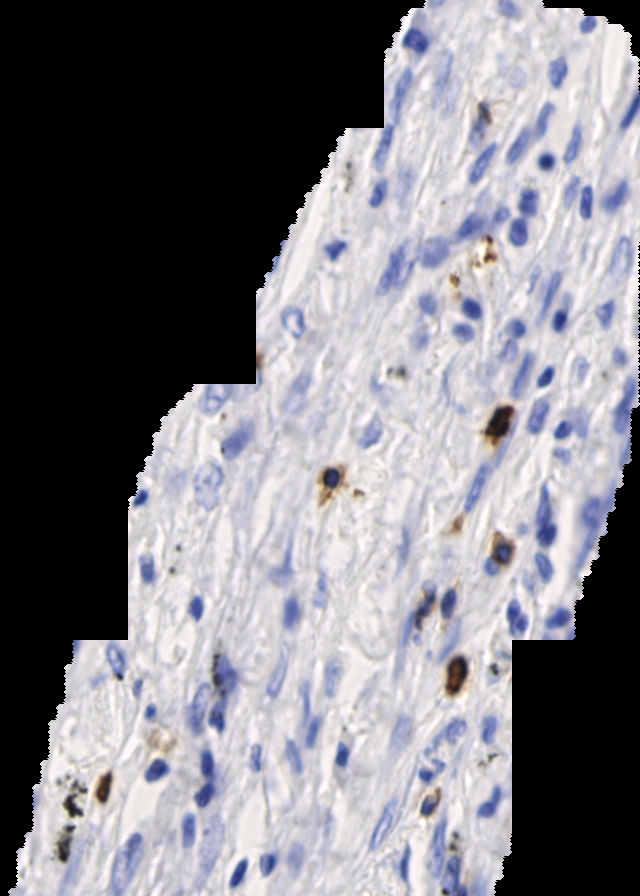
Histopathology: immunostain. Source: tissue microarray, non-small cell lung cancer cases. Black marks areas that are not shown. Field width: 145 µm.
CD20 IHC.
The field consists mainly of stroma.